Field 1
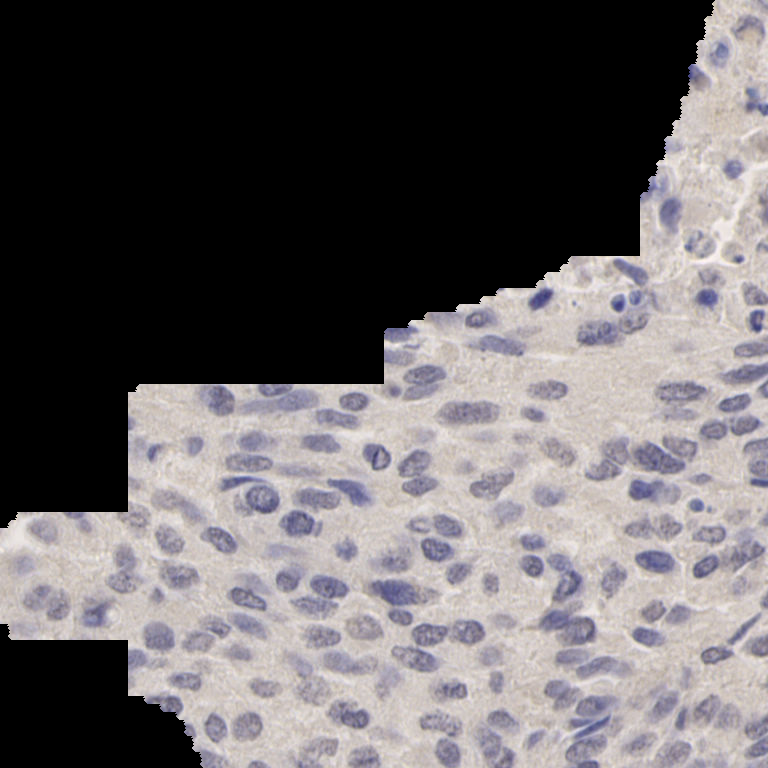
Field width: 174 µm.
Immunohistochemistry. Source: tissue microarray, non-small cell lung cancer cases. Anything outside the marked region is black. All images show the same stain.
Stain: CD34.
The field consists mainly of tumor.
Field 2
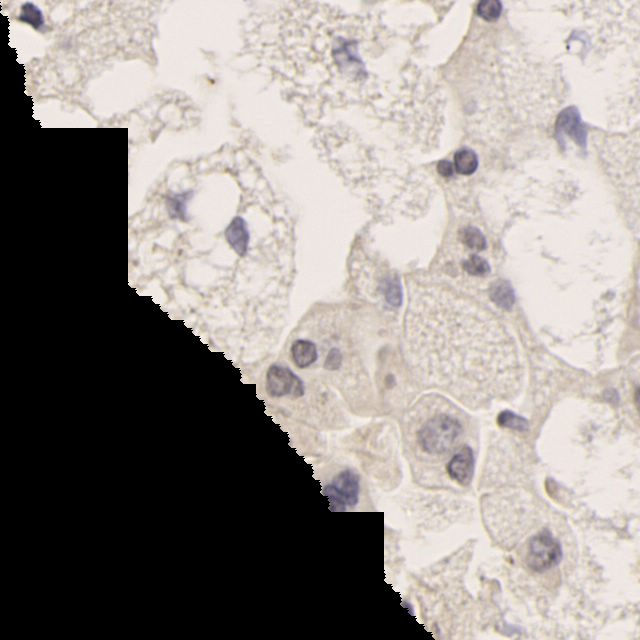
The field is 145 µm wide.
Predominantly tumor.